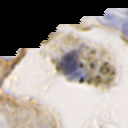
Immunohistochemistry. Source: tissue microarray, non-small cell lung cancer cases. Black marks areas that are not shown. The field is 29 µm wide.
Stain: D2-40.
This field shows alveoli.